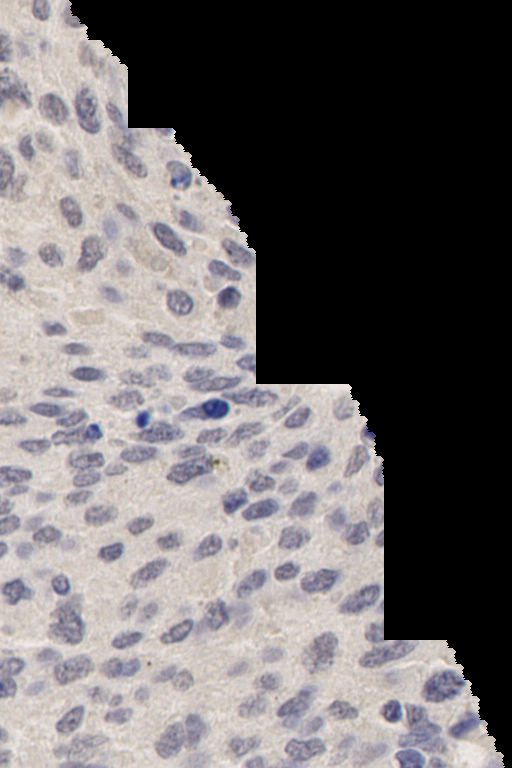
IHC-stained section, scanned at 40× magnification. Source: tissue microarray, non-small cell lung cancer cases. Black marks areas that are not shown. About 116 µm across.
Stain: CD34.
Predominantly tumor cells.